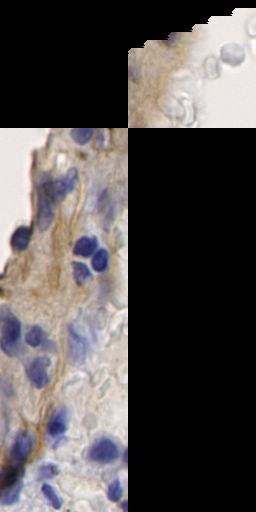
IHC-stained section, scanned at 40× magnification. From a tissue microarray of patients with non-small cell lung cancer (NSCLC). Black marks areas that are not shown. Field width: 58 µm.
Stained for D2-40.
Alveoli.